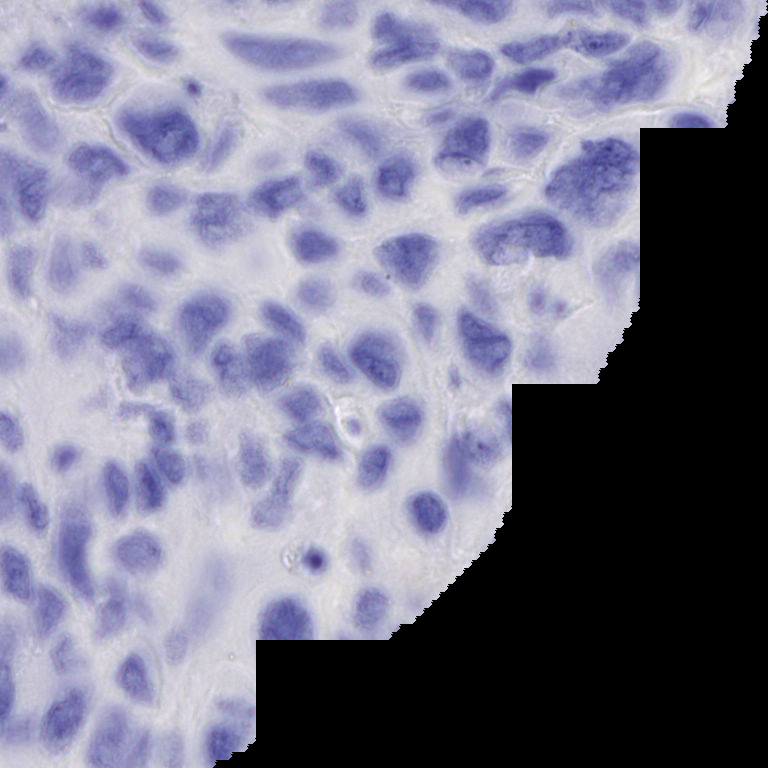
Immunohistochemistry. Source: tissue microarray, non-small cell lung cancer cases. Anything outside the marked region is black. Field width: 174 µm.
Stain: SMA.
{"tissue": "tumor"}